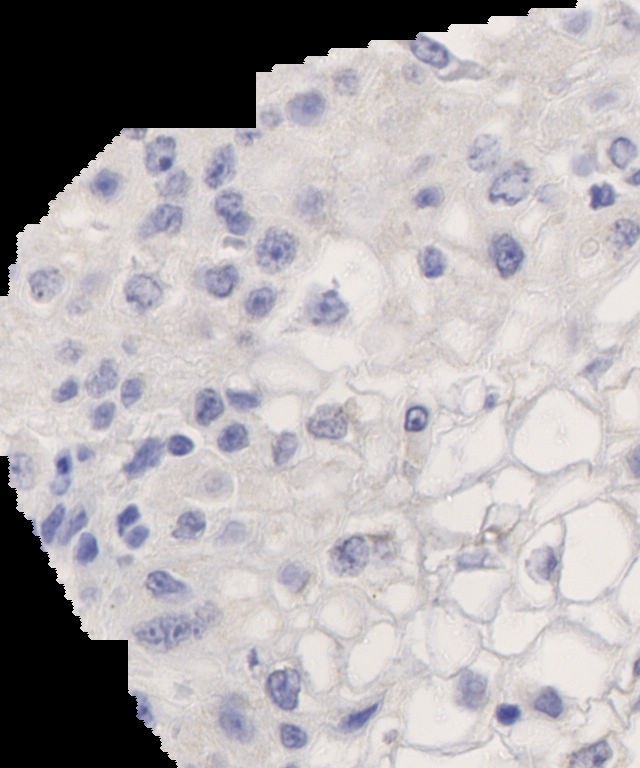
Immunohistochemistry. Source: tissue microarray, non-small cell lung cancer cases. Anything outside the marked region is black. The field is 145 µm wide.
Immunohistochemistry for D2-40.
The region was marked as tumor cells.